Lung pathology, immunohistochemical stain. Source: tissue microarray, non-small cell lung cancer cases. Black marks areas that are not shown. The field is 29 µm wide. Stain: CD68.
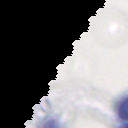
Predominantly alveolar tissue.